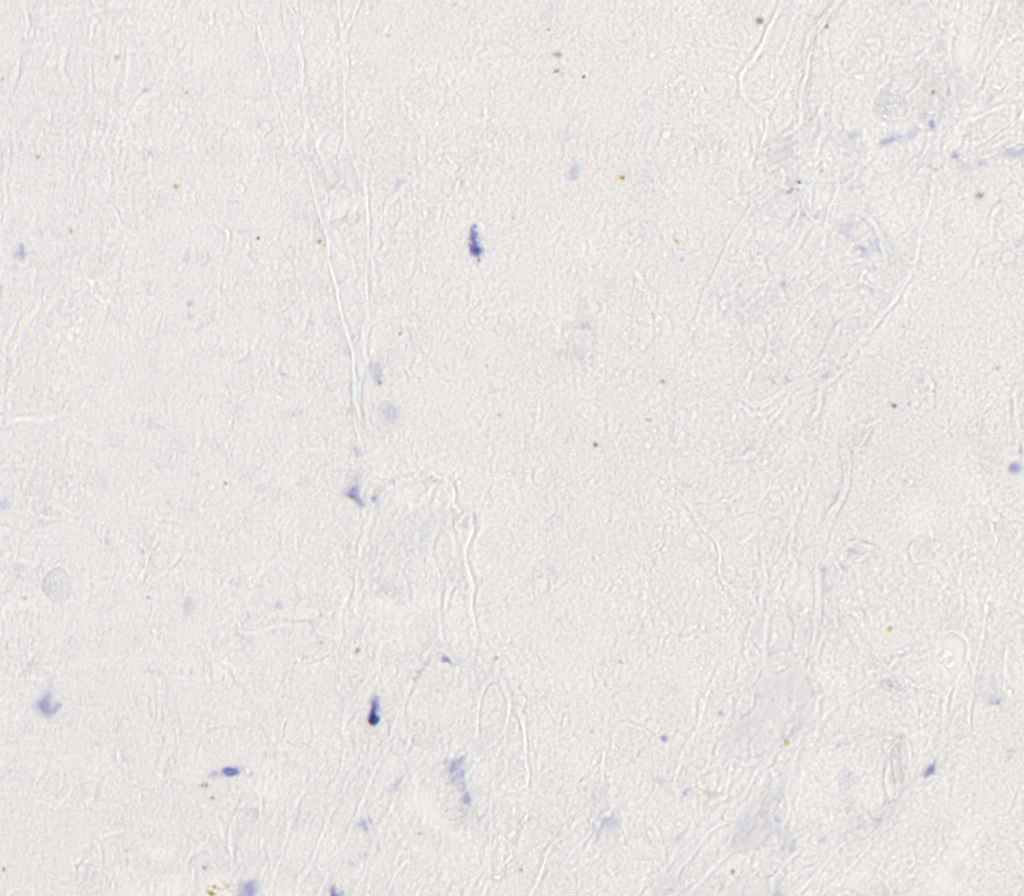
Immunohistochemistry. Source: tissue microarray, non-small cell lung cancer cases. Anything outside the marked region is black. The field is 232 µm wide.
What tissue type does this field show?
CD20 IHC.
Necrosis.